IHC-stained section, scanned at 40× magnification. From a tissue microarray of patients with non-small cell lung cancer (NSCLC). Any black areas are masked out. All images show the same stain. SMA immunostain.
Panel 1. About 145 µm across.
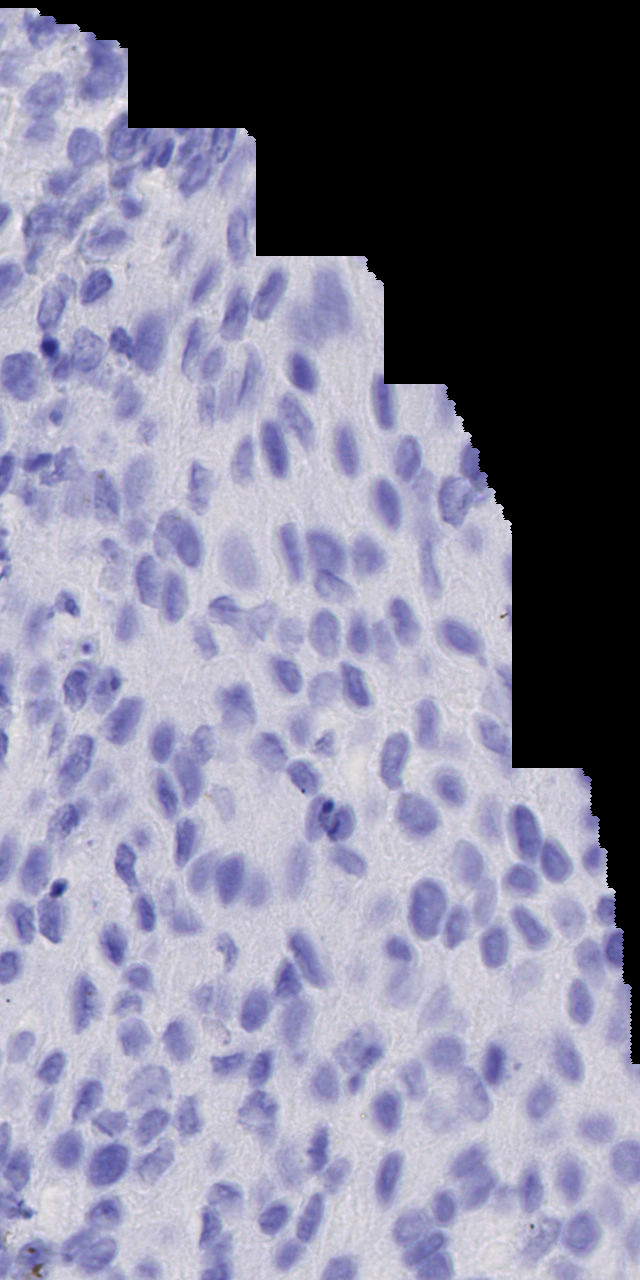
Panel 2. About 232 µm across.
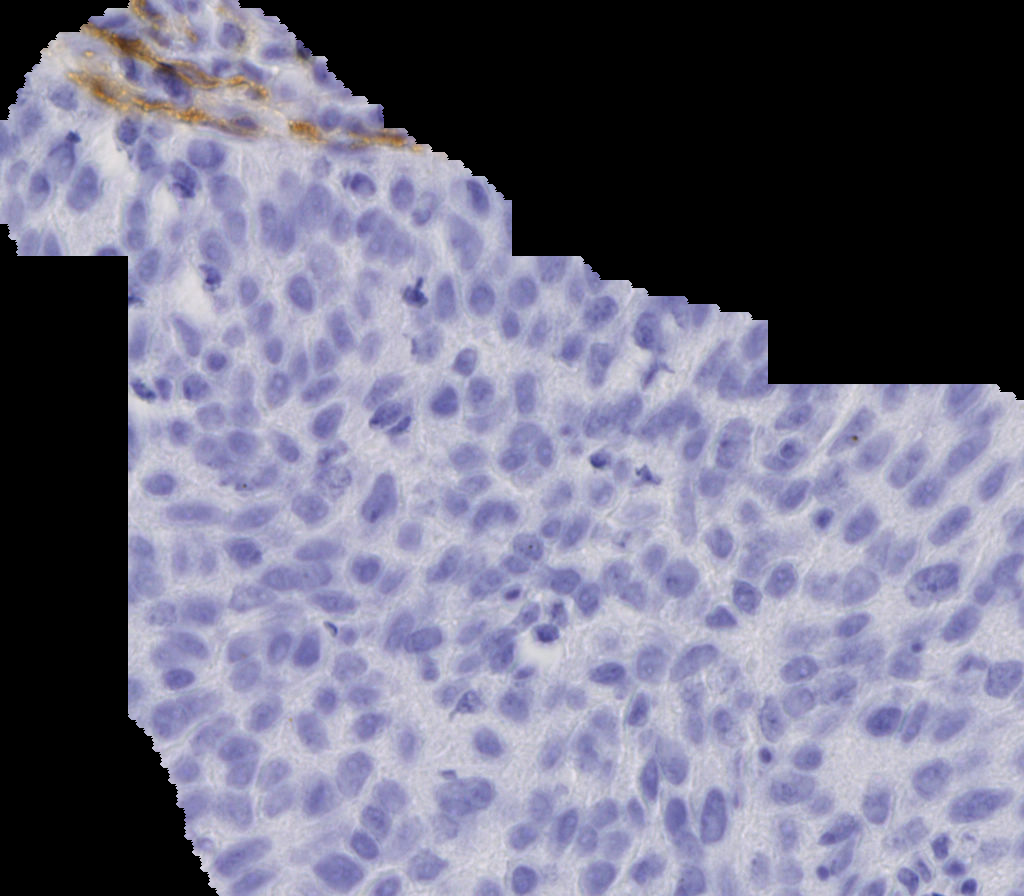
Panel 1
{"tissue": "tumor"}
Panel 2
{"tissue": "tumor"}